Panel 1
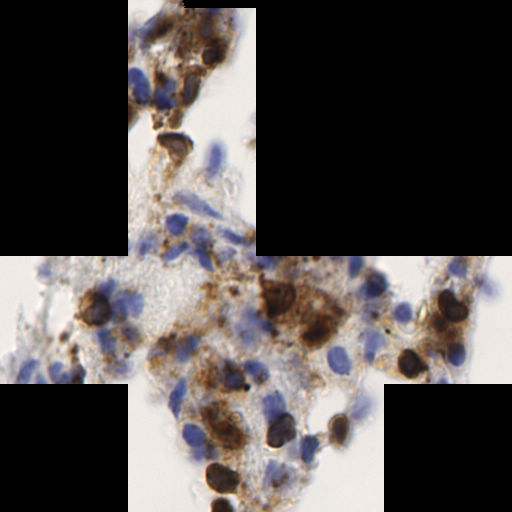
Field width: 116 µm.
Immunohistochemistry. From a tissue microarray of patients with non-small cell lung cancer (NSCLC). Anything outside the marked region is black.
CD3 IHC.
Tissue type: alveolar tissue.
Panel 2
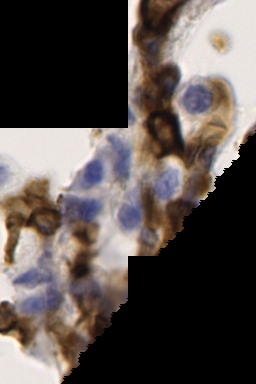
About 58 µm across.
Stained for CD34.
The field consists mainly of alveolar tissue.